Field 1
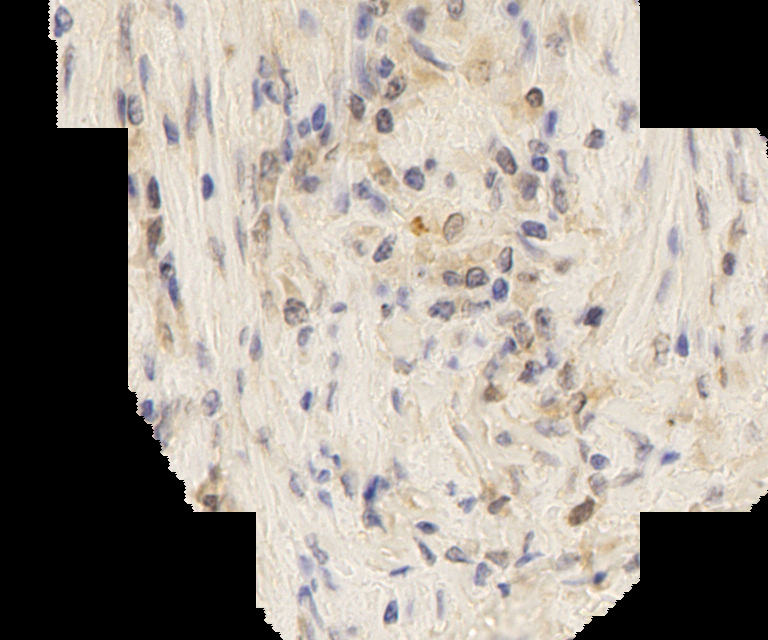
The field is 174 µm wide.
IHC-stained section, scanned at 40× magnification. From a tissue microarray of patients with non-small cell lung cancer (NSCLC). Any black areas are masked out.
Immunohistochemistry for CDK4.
The field consists mainly of stromal tissue.
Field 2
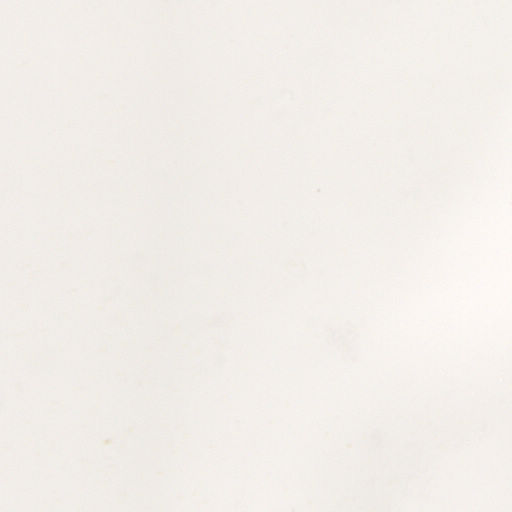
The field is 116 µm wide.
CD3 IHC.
Background.
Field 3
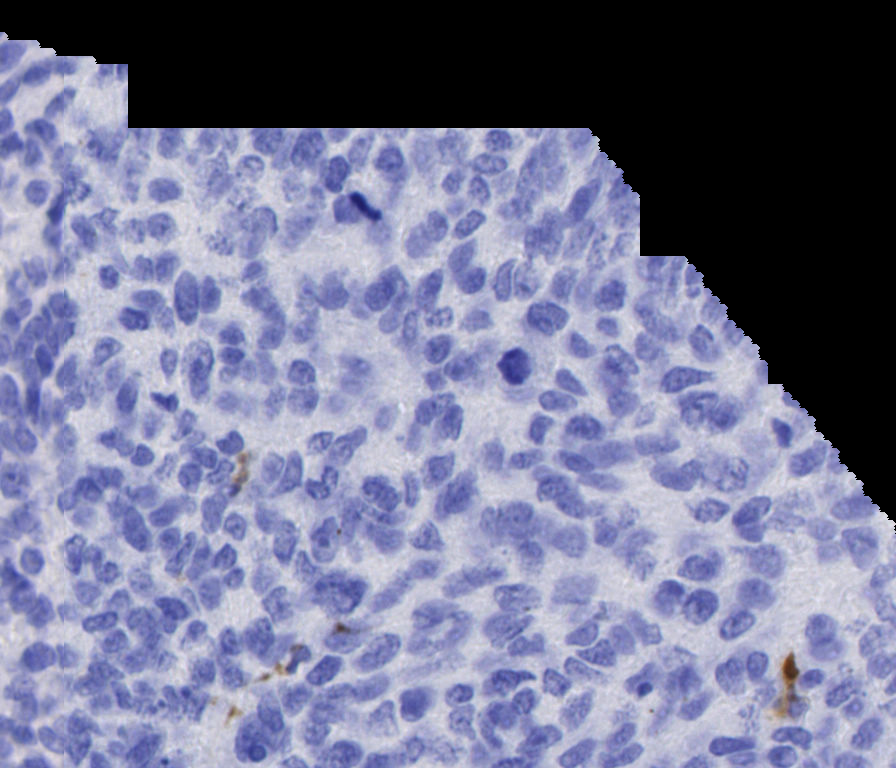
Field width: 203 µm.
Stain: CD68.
Tissue type: tumor.
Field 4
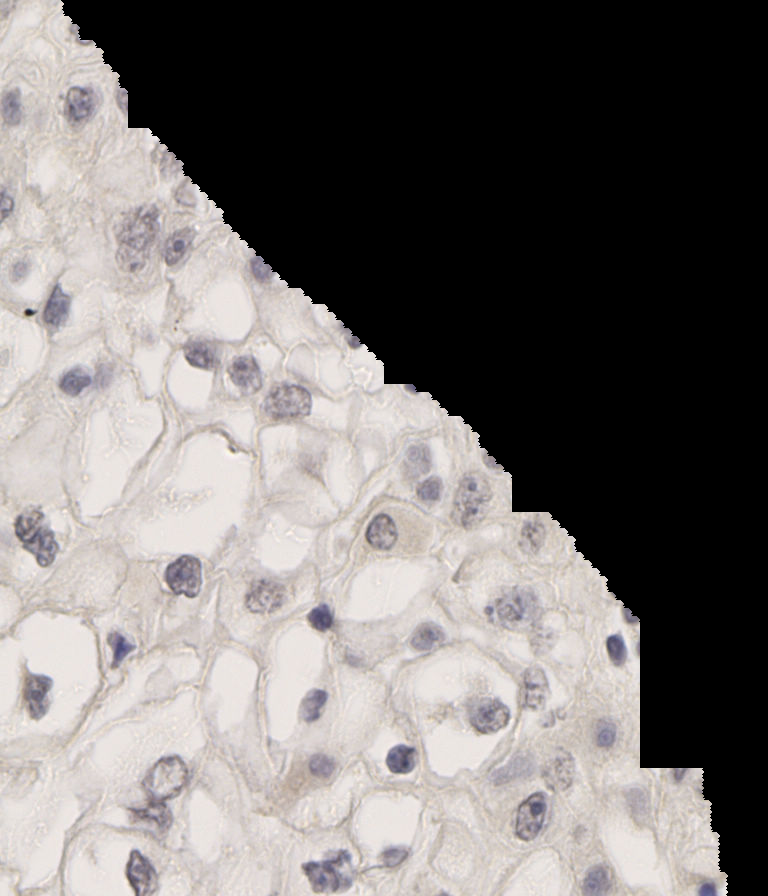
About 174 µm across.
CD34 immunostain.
Predominantly tumor.